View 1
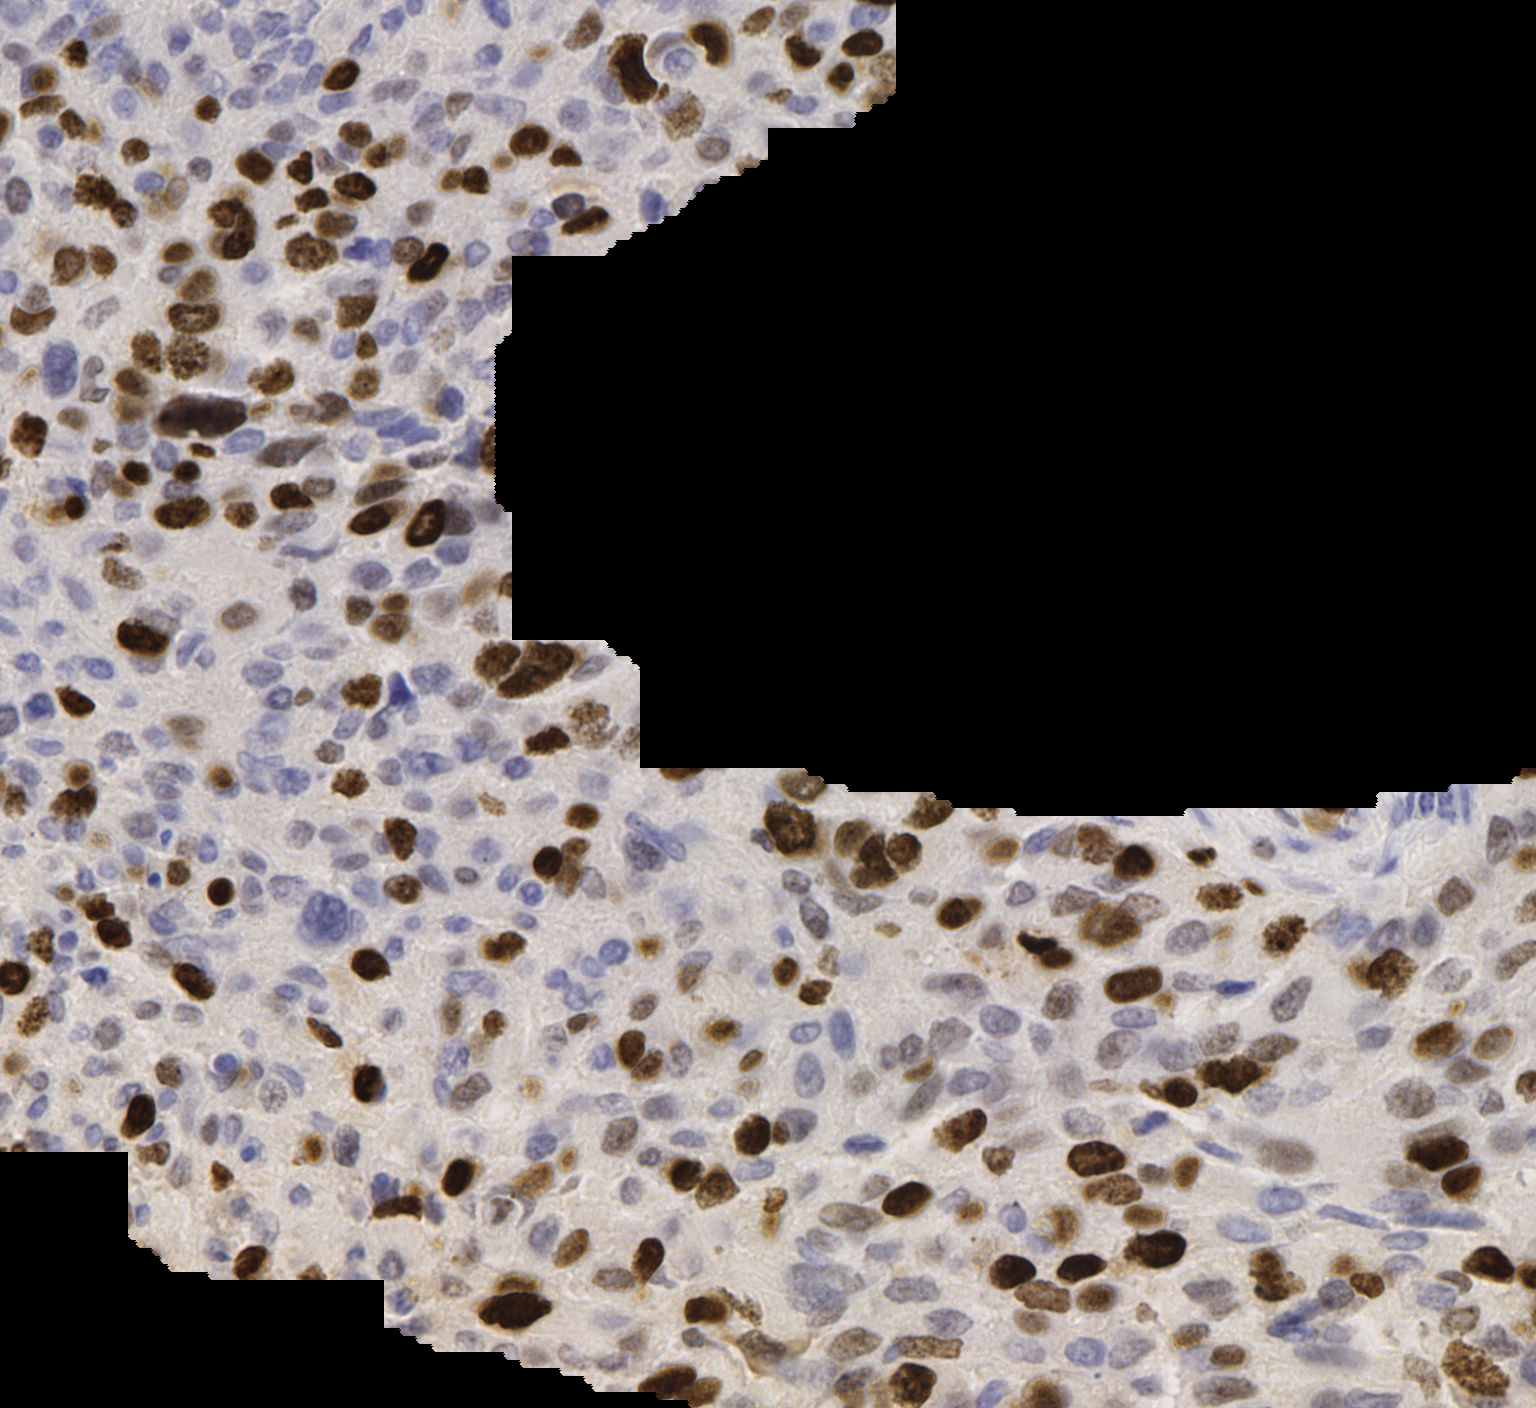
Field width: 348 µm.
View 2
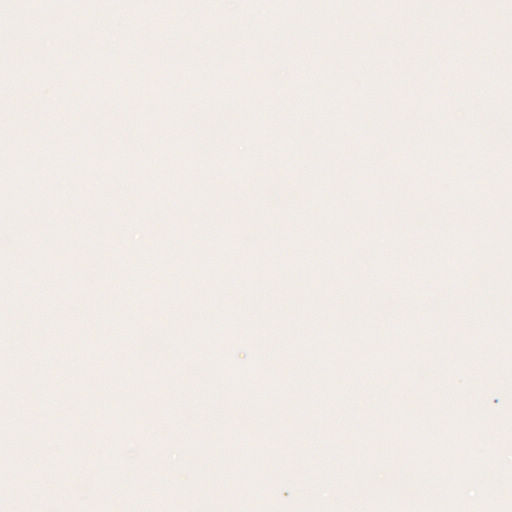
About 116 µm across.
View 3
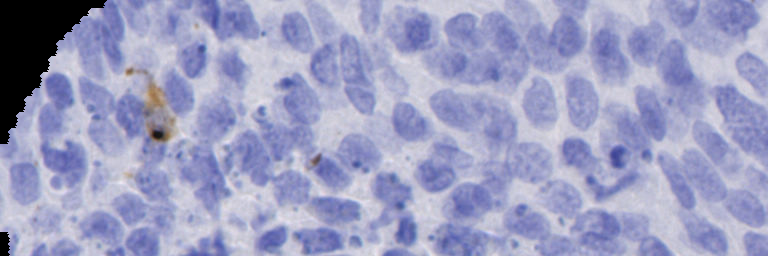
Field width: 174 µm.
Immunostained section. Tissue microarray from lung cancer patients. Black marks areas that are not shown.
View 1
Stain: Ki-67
Tissue: tumor
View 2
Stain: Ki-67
Tissue: background
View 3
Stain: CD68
Tissue: tumor